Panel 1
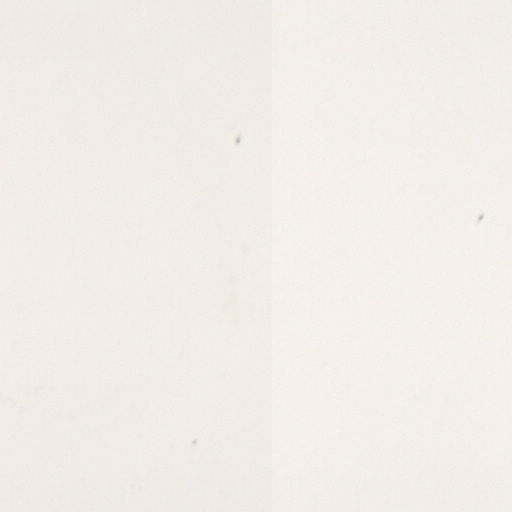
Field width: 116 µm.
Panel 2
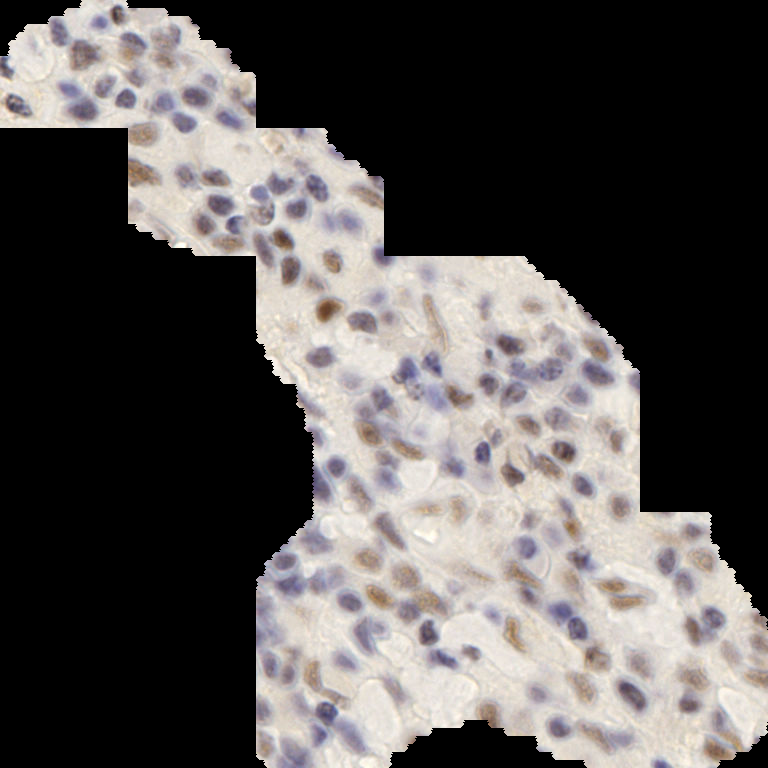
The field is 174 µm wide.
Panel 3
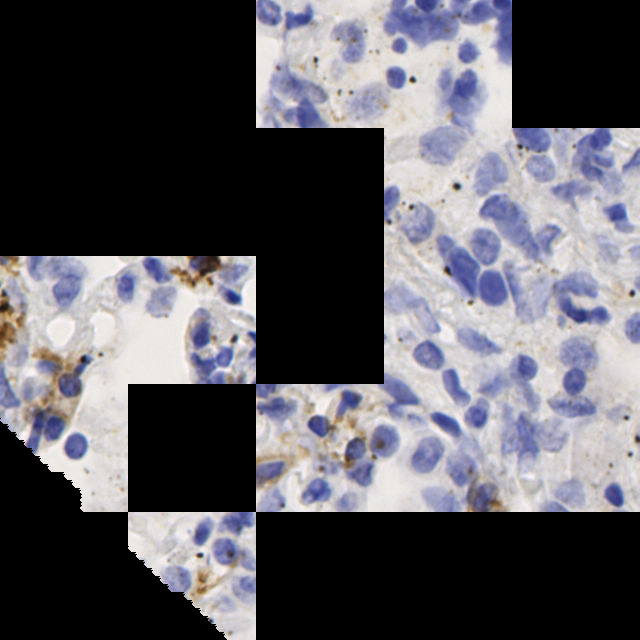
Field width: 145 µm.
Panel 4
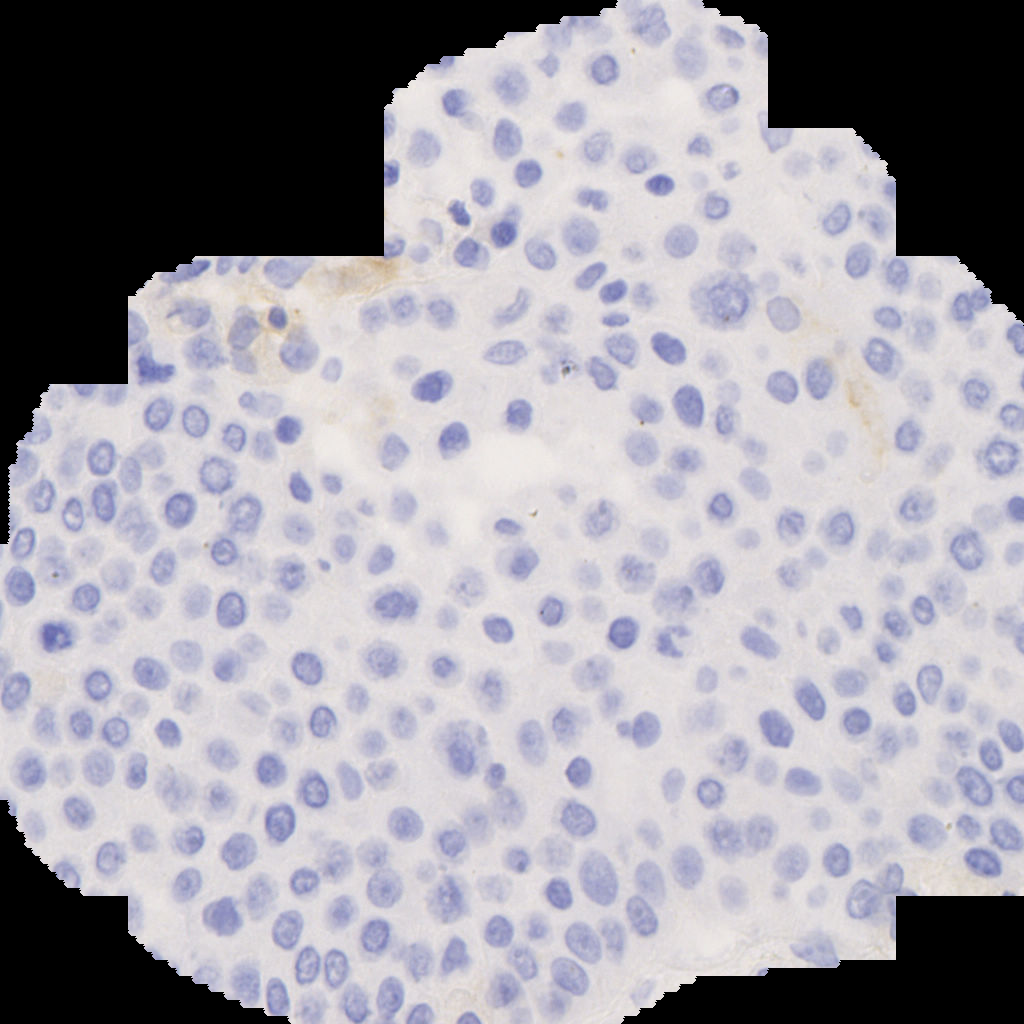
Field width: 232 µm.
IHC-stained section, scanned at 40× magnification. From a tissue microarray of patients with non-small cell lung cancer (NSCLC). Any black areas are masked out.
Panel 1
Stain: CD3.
Background.
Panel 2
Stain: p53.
Tissue type: immune cells.
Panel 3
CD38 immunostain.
Alveoli.
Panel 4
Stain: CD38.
Tumor tissue.